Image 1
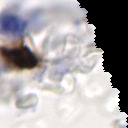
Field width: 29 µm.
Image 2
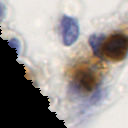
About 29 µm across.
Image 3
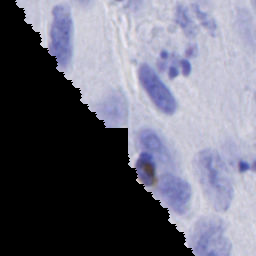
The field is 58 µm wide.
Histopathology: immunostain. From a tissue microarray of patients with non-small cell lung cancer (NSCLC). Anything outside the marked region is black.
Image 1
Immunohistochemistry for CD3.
Predominantly alveoli.
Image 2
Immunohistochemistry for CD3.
This field shows alveoli.
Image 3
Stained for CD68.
Predominantly tumor tissue.